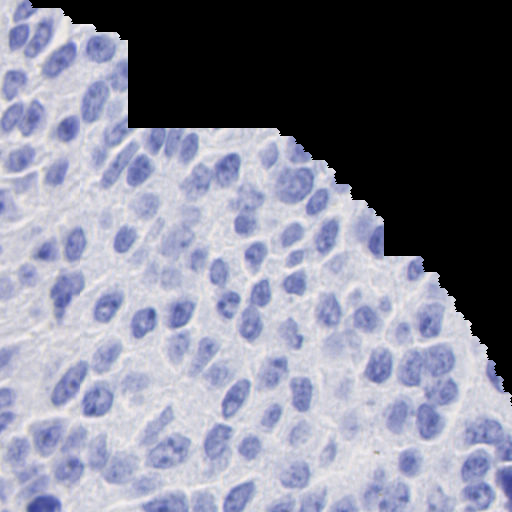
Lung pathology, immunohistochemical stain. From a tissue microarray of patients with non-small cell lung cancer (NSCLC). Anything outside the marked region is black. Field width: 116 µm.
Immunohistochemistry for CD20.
The region was marked as tumor.